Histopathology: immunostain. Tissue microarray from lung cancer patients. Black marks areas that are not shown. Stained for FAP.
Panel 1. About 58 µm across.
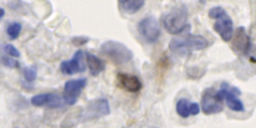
{"tissue": "alveoli"}
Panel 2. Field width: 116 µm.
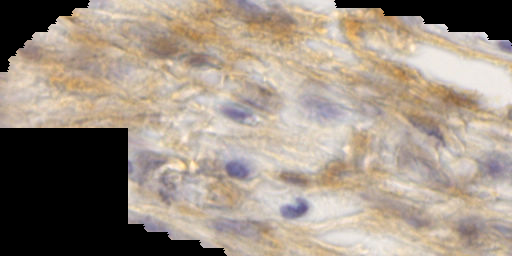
{"tissue": "stroma"}